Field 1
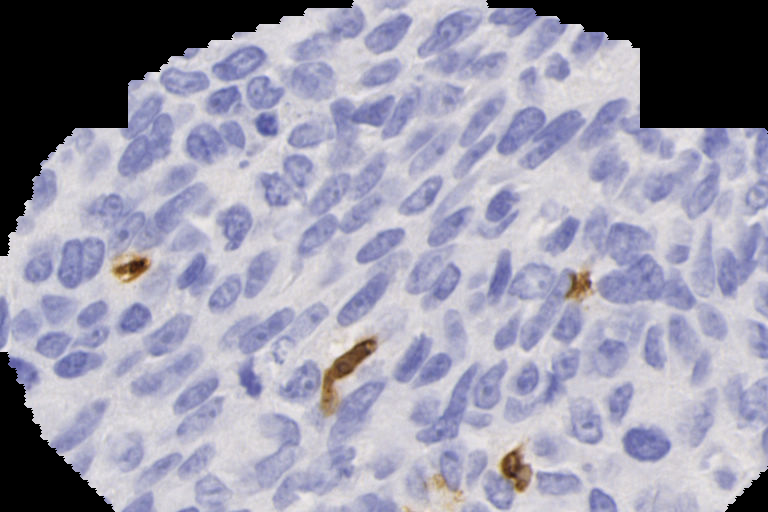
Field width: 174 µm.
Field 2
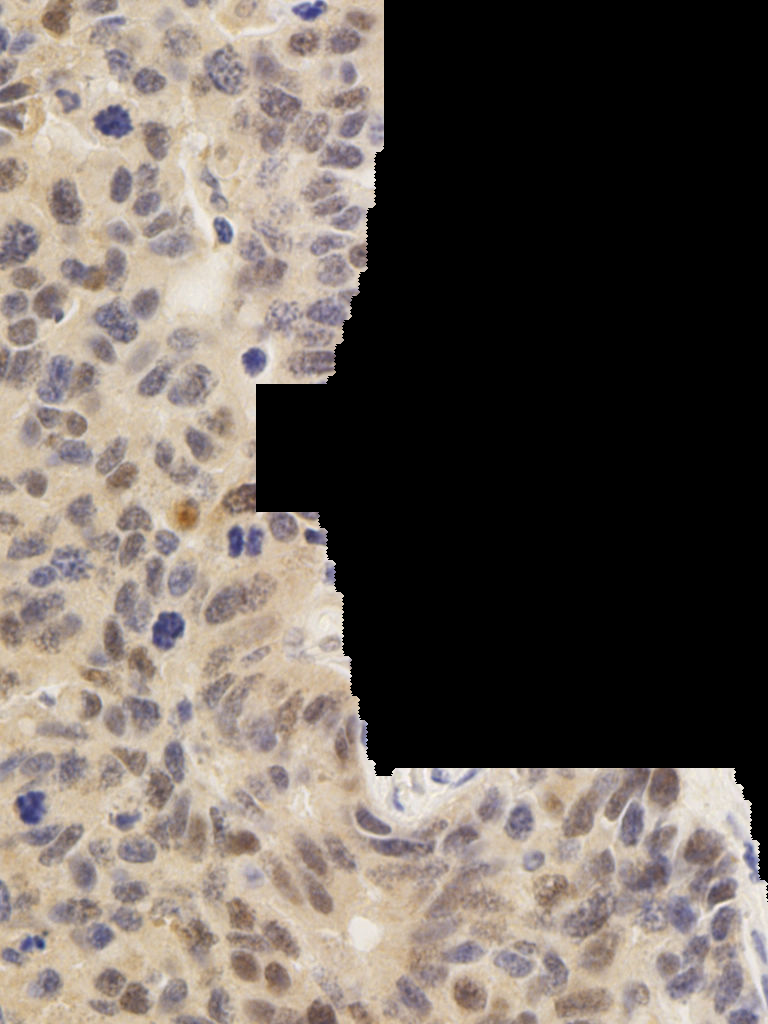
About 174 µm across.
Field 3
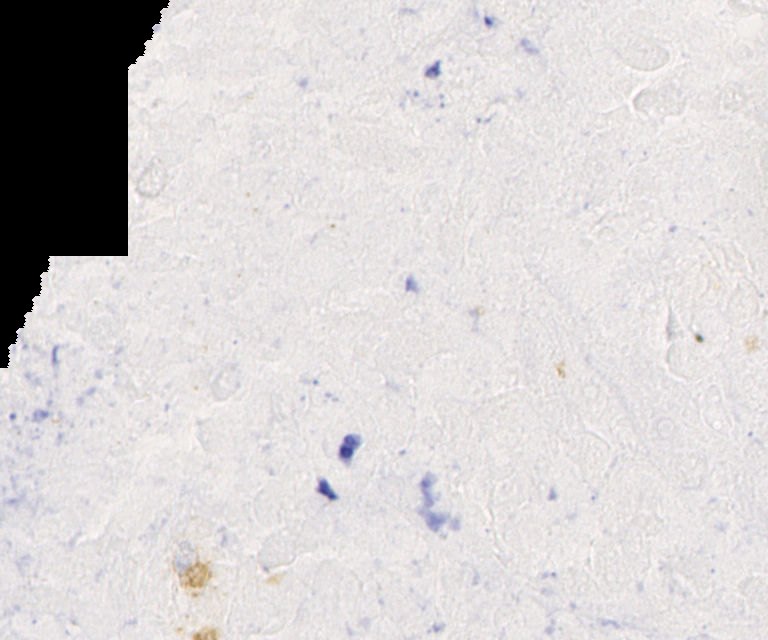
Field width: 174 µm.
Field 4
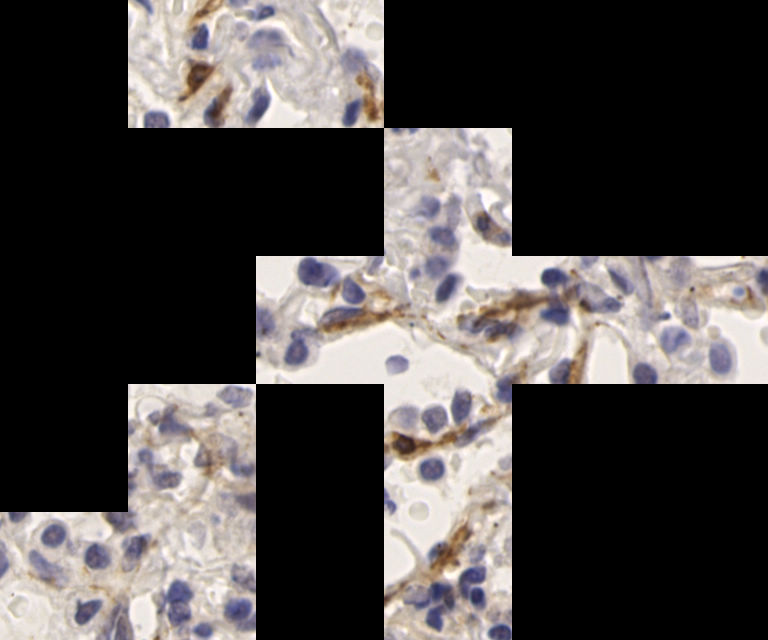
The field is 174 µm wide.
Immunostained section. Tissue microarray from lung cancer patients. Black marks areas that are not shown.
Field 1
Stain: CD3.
{"tissue": "tumor"}
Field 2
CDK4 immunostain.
{"tissue": "tumor"}
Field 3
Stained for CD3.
{"tissue": "necrosis"}
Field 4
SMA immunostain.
{"tissue": "alveoli"}